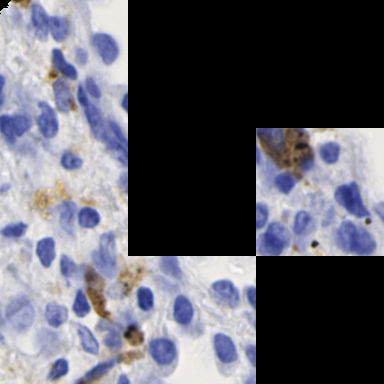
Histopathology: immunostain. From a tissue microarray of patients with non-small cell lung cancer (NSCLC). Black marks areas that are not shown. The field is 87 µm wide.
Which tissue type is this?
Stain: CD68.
Alveoli.